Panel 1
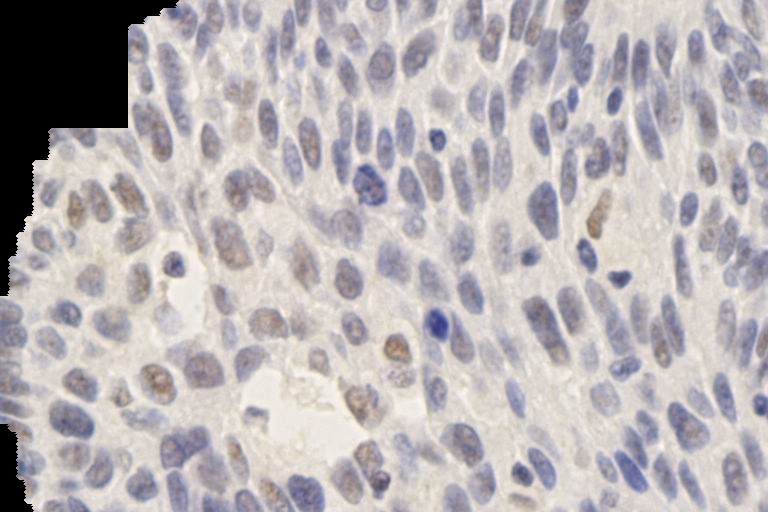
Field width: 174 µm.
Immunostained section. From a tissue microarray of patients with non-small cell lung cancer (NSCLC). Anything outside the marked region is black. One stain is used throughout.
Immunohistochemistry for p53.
The region was marked as tumor tissue.
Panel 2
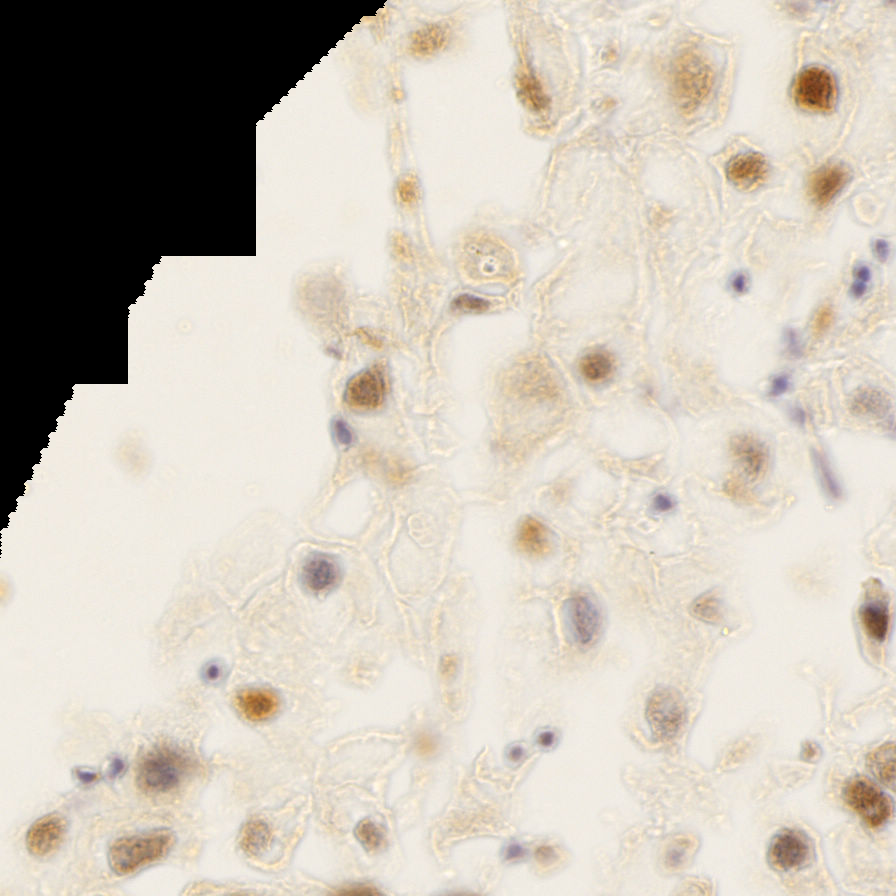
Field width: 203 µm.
Predominantly tumor tissue.
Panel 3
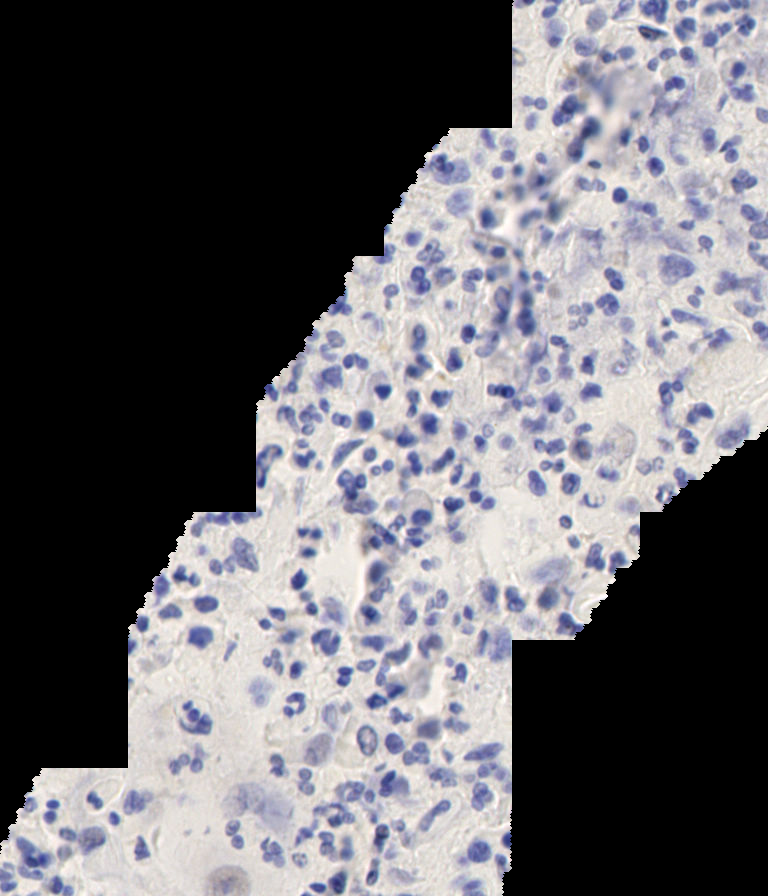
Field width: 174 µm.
The field consists mainly of stroma.